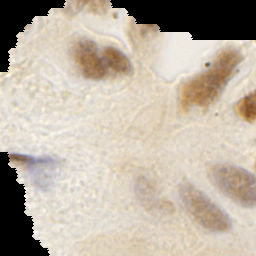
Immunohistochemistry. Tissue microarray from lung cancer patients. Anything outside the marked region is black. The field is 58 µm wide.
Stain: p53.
This field shows tumor cells.